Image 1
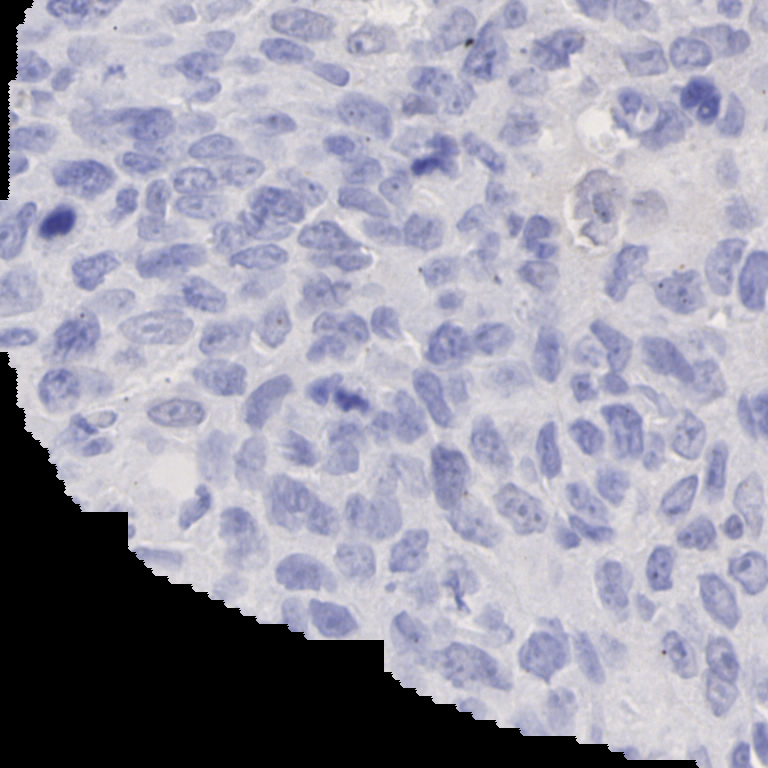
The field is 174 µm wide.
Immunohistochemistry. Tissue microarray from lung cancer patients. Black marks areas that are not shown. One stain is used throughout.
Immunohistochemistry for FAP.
The field consists mainly of tumor tissue.
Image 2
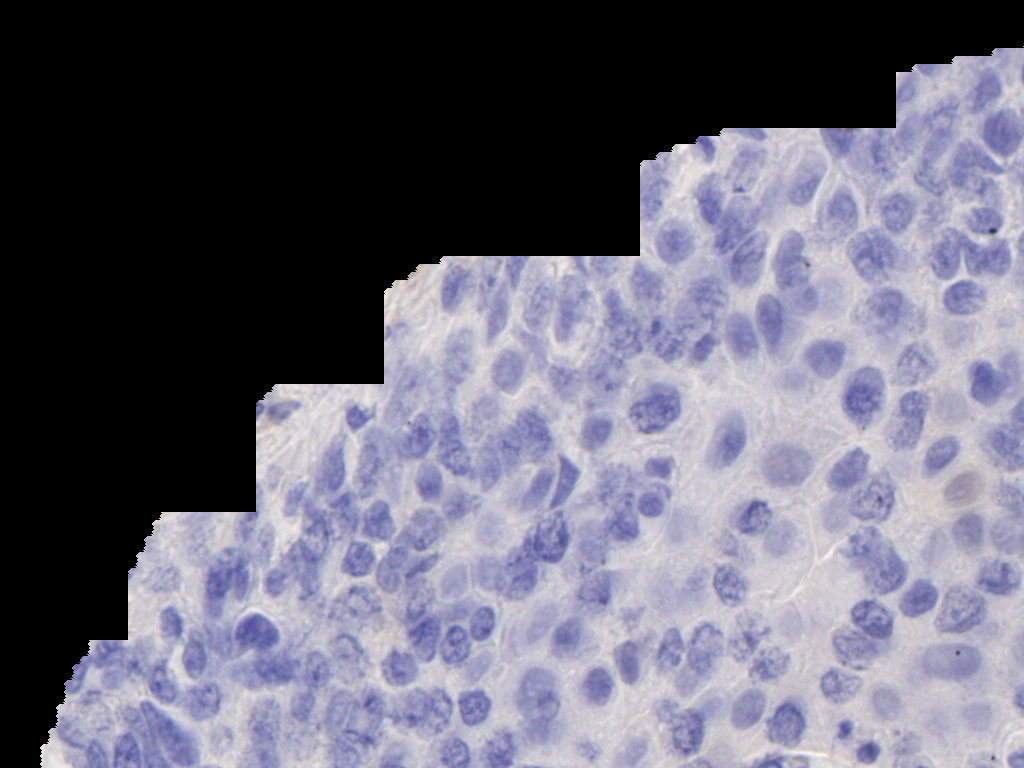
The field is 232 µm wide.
Predominantly tumor tissue.
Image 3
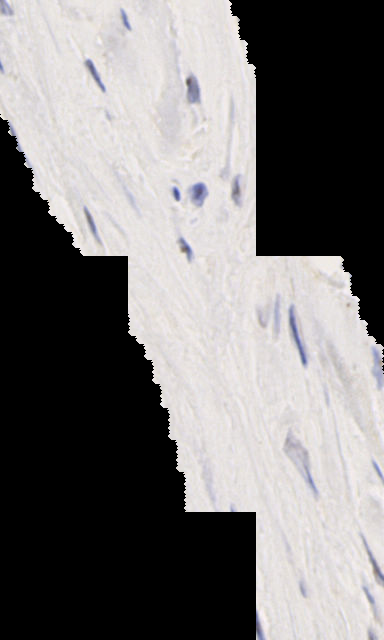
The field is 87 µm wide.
Tissue type: stroma.
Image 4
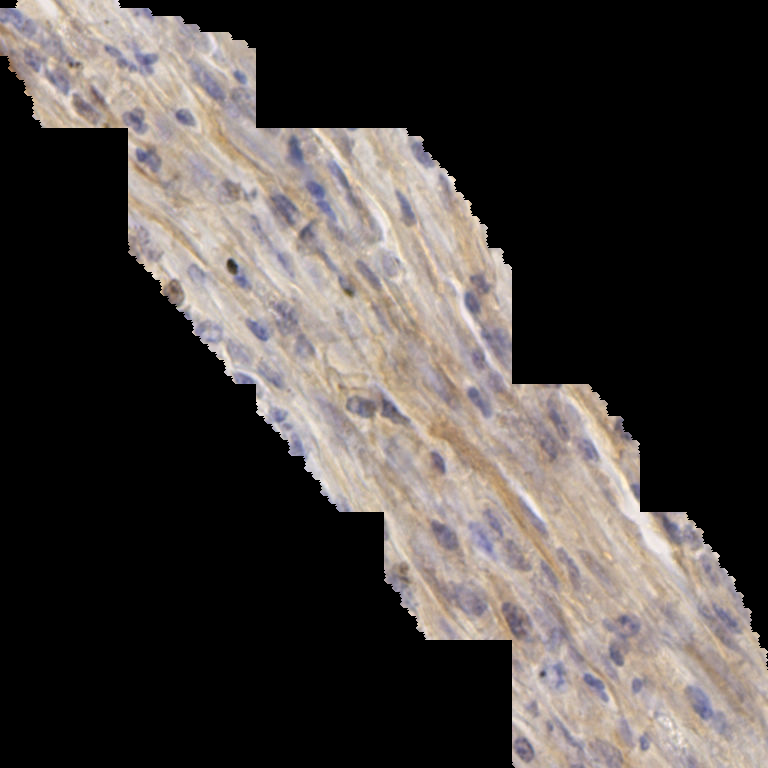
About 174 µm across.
This field shows stroma.